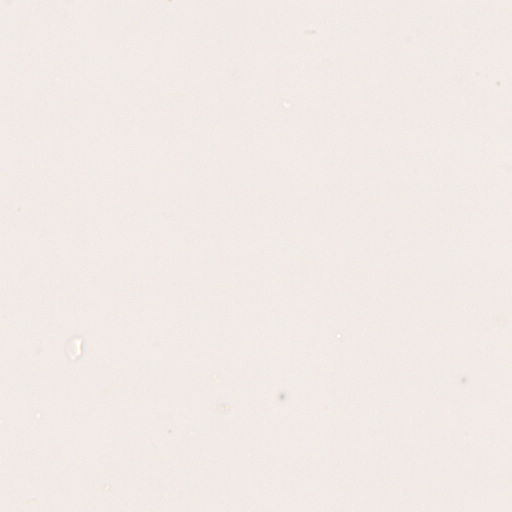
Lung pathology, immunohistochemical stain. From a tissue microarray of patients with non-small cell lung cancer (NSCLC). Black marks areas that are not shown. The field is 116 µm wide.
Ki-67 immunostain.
Background.